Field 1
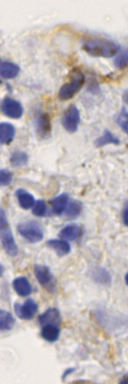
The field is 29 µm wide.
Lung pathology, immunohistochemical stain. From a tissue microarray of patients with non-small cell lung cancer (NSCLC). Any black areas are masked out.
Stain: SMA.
Tissue type: alveoli.
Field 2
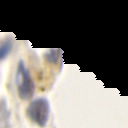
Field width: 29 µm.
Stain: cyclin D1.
Predominantly alveoli.